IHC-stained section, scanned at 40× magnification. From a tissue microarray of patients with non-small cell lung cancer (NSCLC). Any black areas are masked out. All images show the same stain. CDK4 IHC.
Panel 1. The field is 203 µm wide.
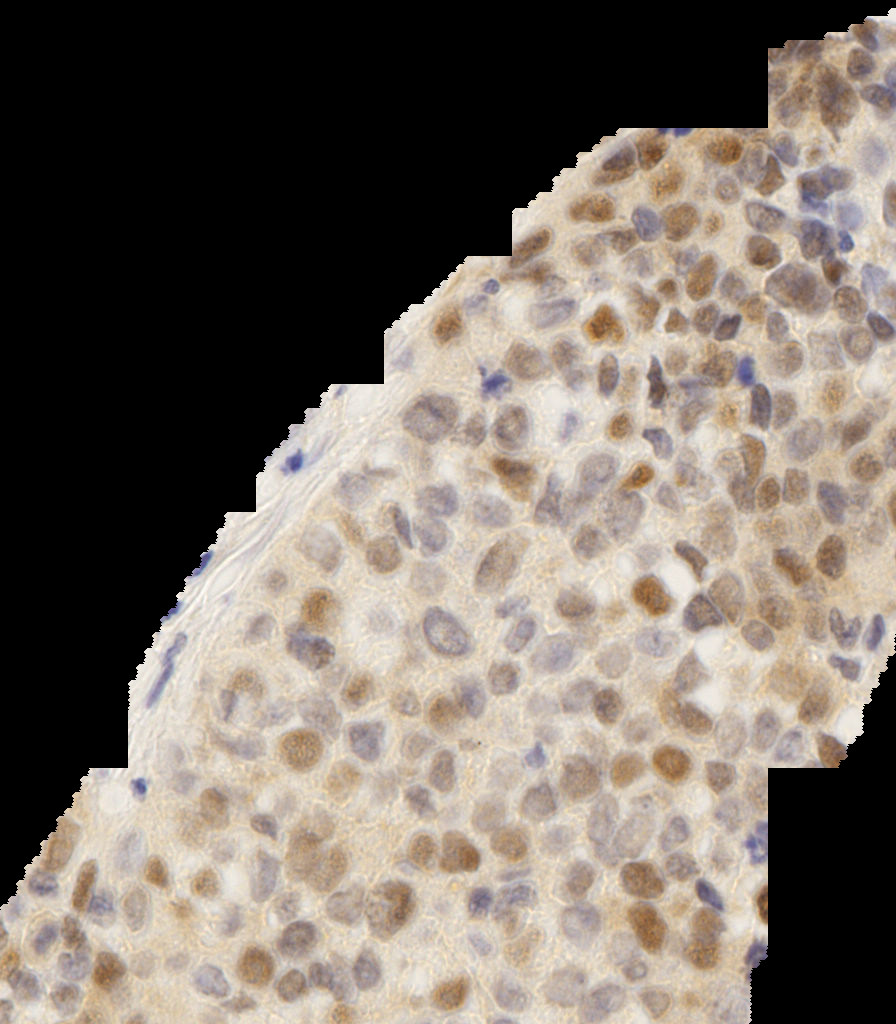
Tissue: tumor
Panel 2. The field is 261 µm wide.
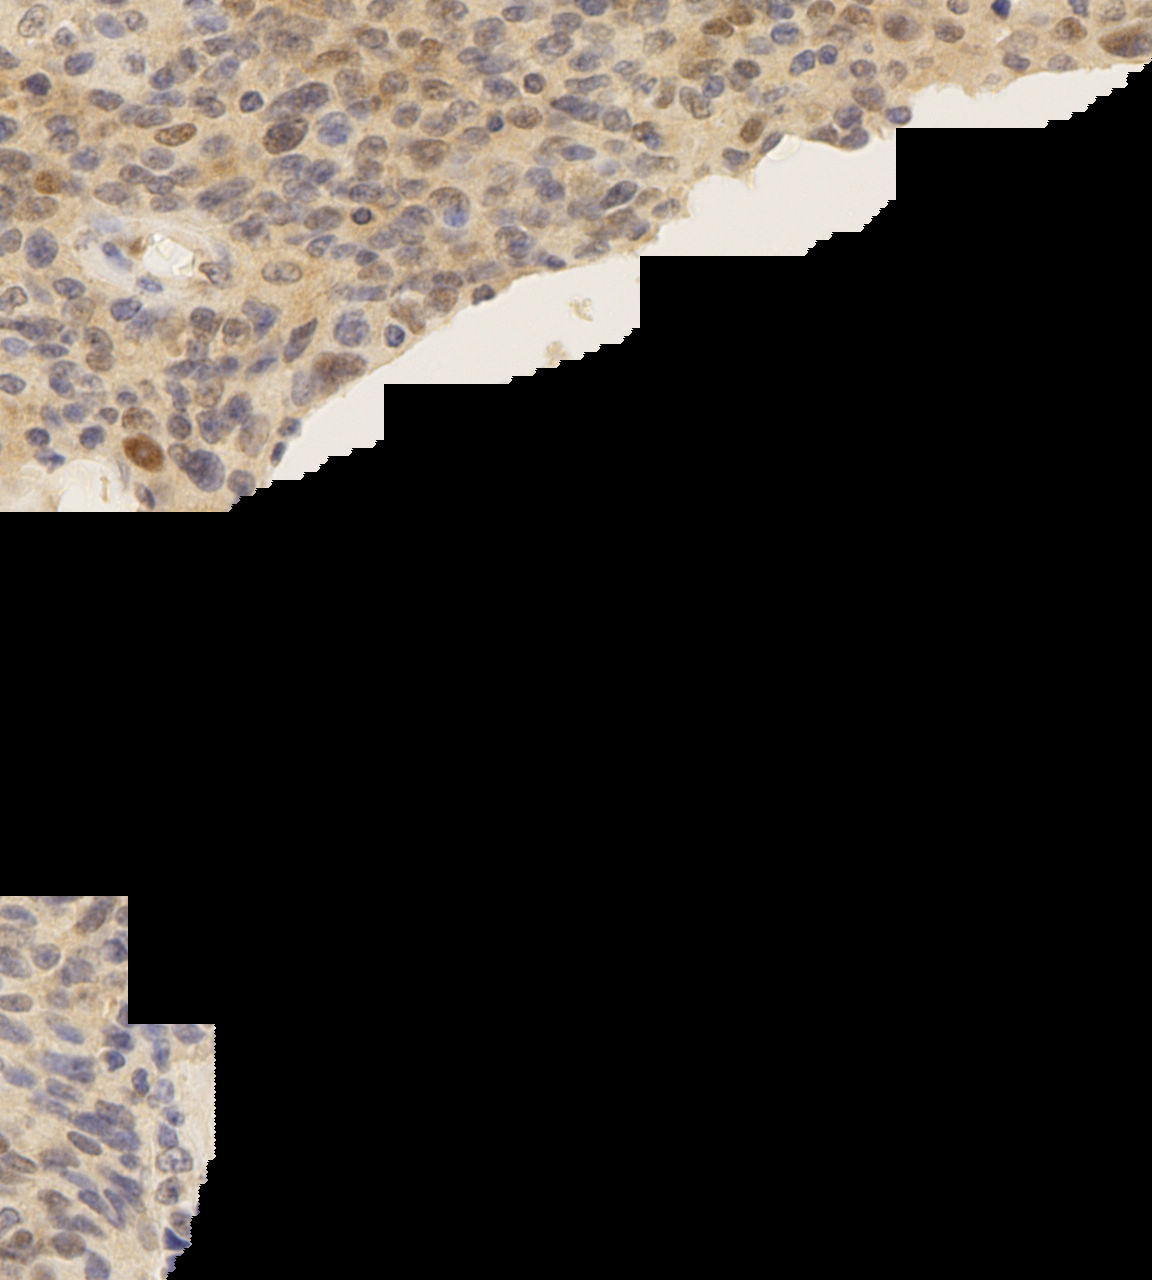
Tissue: tumor